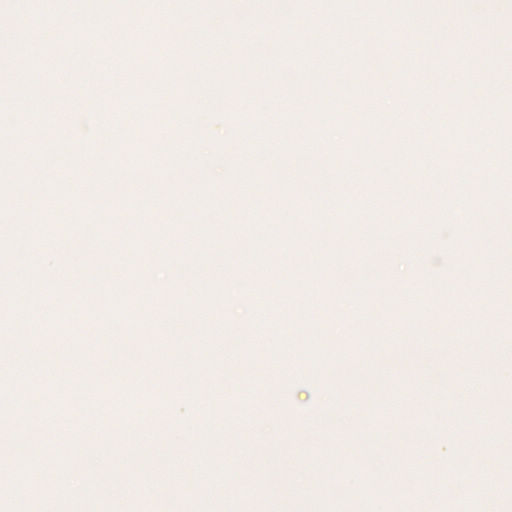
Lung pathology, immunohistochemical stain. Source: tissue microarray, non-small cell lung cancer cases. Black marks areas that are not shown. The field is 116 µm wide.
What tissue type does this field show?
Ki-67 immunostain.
Background.